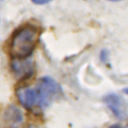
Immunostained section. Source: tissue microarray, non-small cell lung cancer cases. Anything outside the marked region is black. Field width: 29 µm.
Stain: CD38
Tissue: alveoli